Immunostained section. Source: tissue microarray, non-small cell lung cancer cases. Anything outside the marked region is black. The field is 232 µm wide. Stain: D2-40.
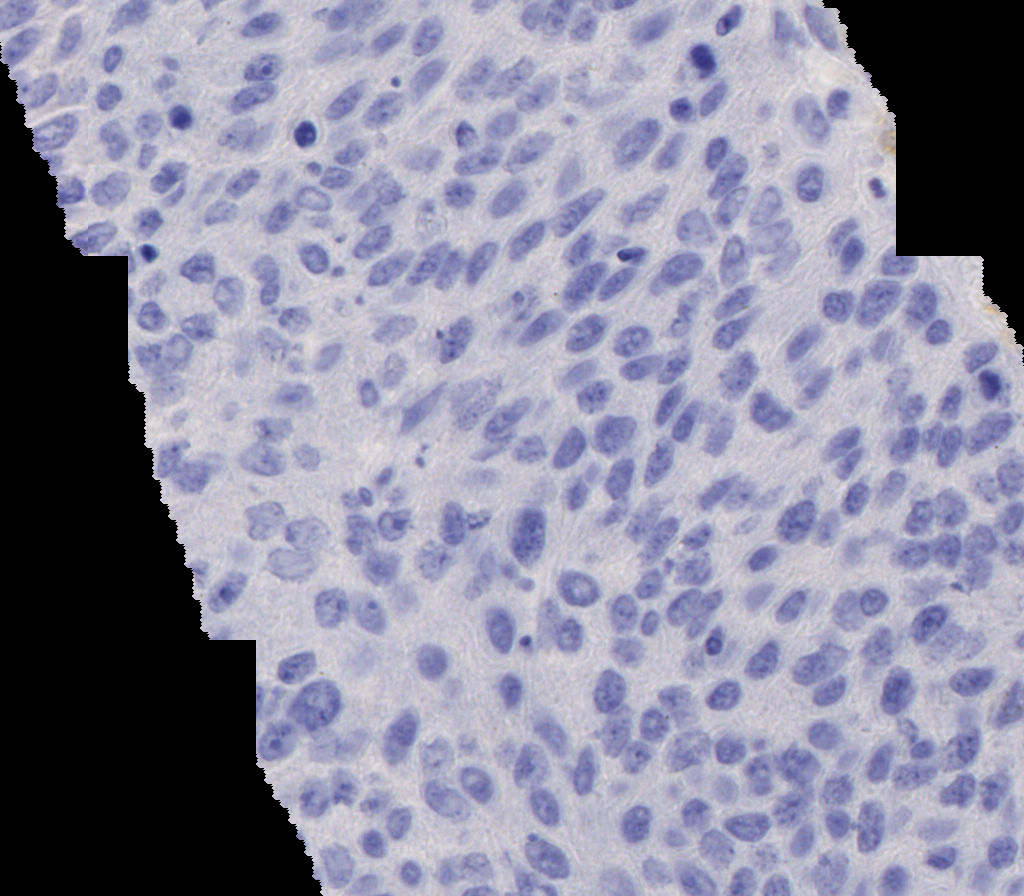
Predominantly tumor.